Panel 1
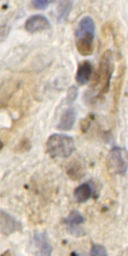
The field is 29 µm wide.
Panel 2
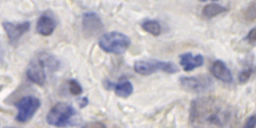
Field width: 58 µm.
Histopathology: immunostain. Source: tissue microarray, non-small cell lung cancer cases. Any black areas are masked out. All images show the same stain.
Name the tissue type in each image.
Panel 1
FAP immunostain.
Alveolar tissue.
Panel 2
Alveolar tissue.